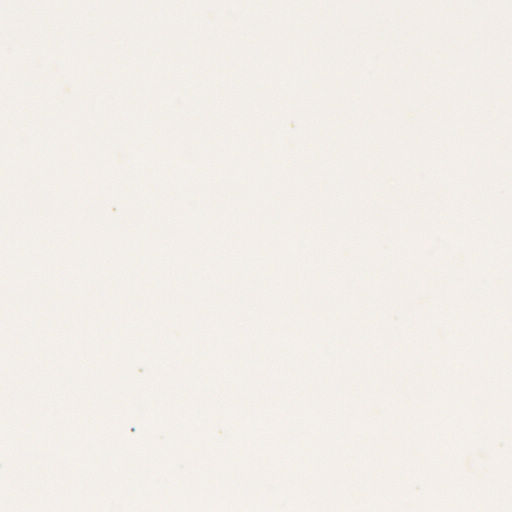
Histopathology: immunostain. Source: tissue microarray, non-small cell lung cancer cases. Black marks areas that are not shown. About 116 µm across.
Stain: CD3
Tissue: background